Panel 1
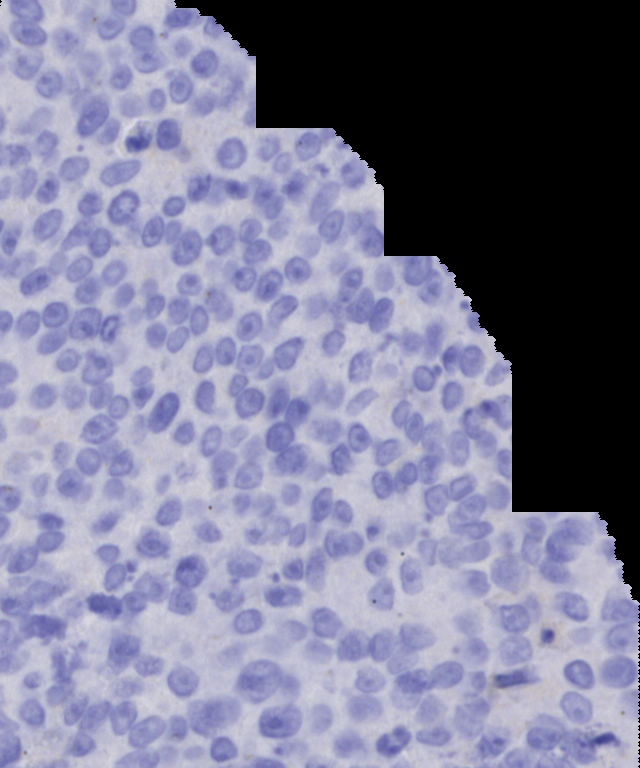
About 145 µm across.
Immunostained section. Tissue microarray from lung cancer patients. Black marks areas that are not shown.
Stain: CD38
Tissue: tumor
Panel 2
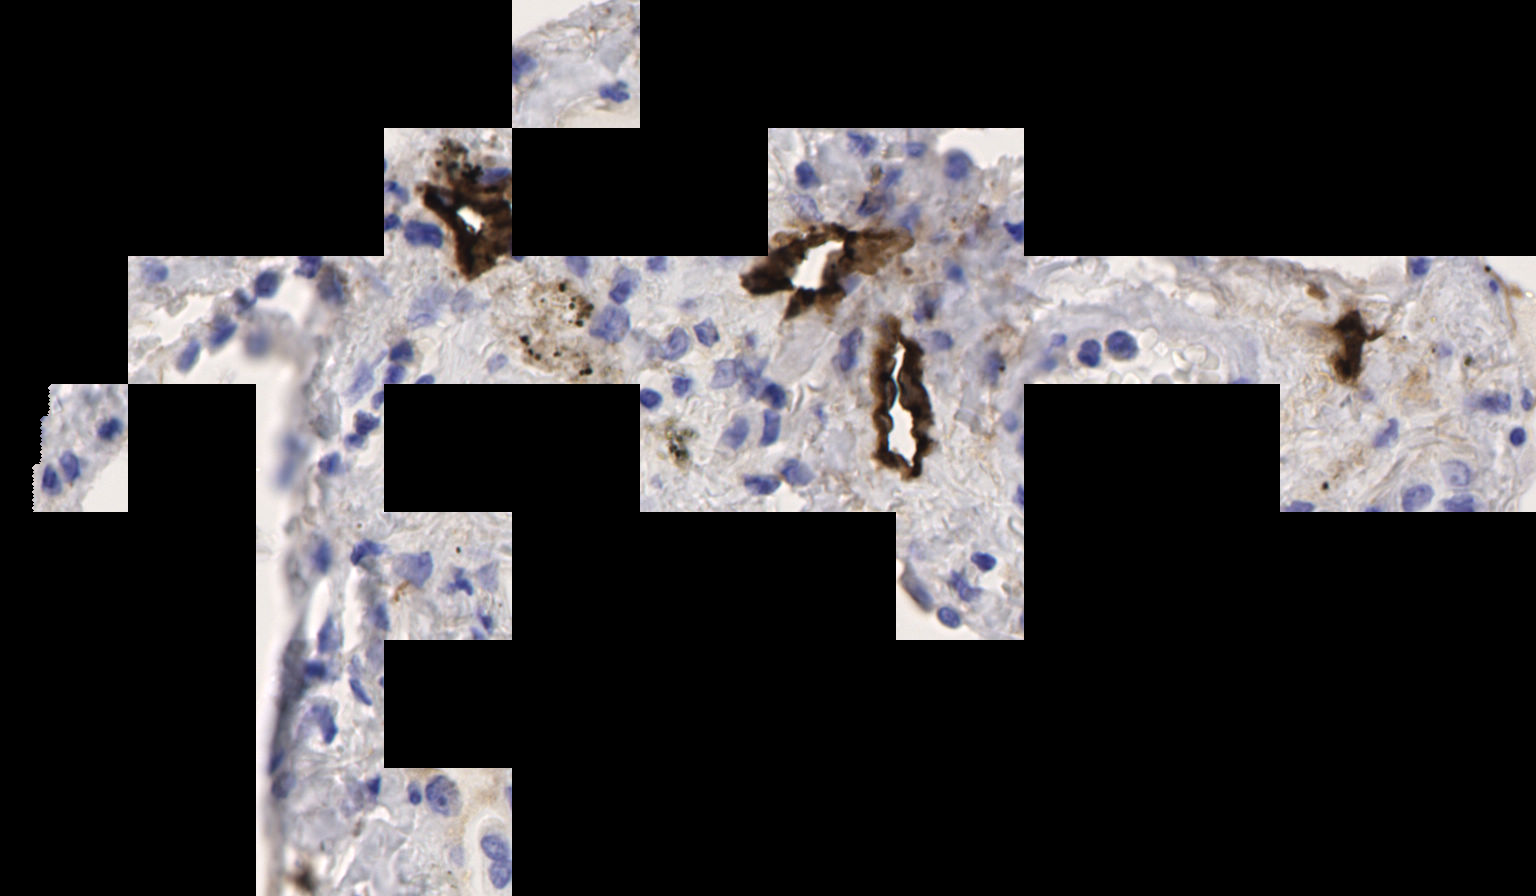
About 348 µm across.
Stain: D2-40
Tissue: alveoli
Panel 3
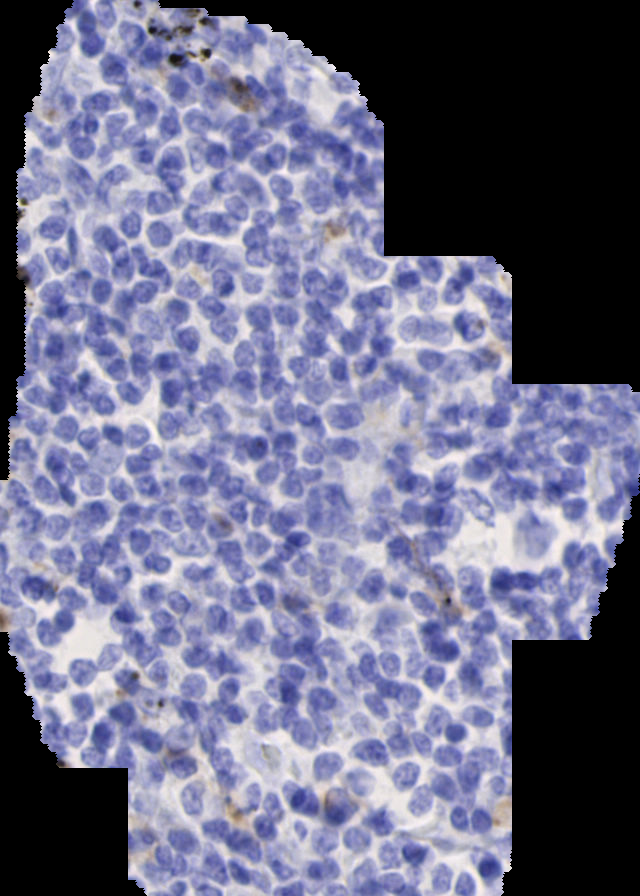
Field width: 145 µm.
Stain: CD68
Tissue: immune cells